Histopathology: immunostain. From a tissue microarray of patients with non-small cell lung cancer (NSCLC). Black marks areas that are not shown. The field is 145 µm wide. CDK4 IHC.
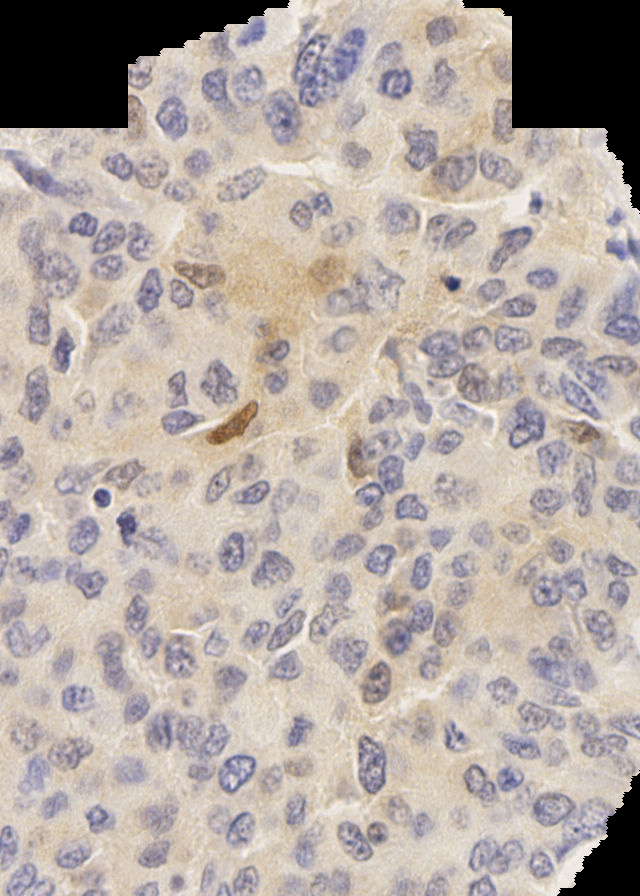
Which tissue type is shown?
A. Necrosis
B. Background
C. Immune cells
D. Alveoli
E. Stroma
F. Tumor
F. Tumor